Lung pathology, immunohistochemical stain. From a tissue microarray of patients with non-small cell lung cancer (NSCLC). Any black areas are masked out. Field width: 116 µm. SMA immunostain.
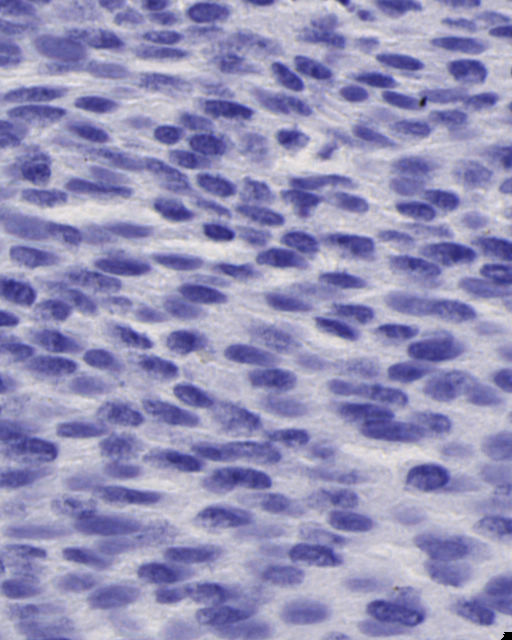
The region was marked as tumor.